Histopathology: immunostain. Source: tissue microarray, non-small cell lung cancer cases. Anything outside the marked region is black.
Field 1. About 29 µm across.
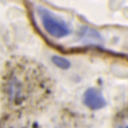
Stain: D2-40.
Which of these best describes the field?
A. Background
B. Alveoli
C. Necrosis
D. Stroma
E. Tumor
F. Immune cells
B. Alveoli
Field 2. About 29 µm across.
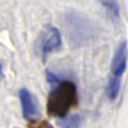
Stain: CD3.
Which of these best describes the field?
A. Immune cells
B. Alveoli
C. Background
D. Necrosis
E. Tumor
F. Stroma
B. Alveoli